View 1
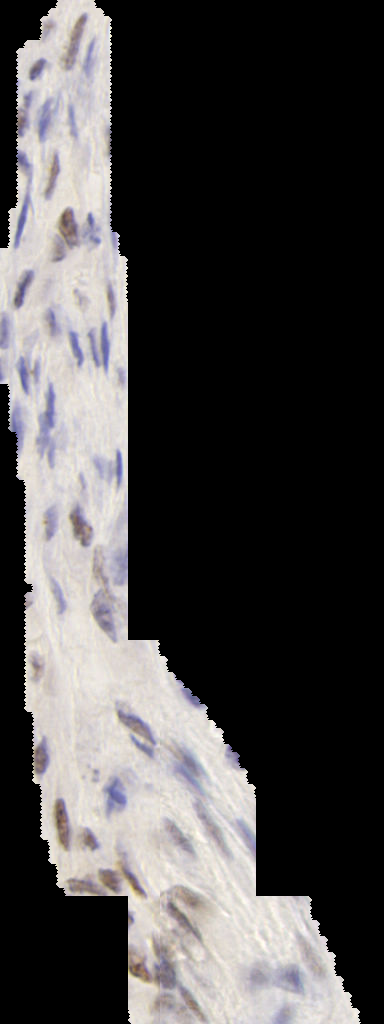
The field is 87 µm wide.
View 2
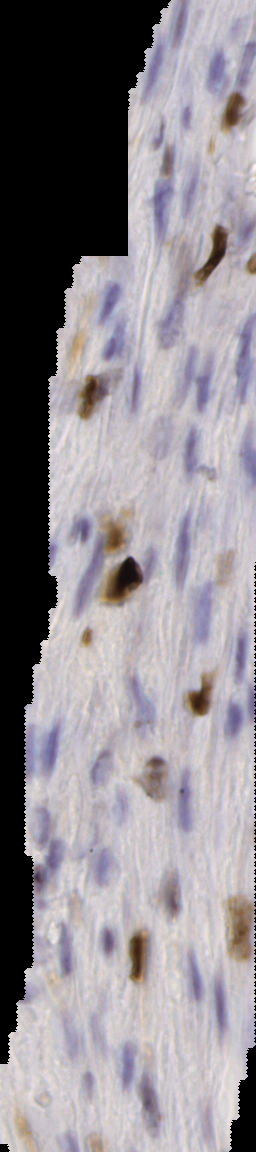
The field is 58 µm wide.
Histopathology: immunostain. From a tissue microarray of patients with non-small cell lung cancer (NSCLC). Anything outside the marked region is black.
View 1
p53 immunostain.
Stromal tissue.
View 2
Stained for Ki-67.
The field consists mainly of stromal tissue.